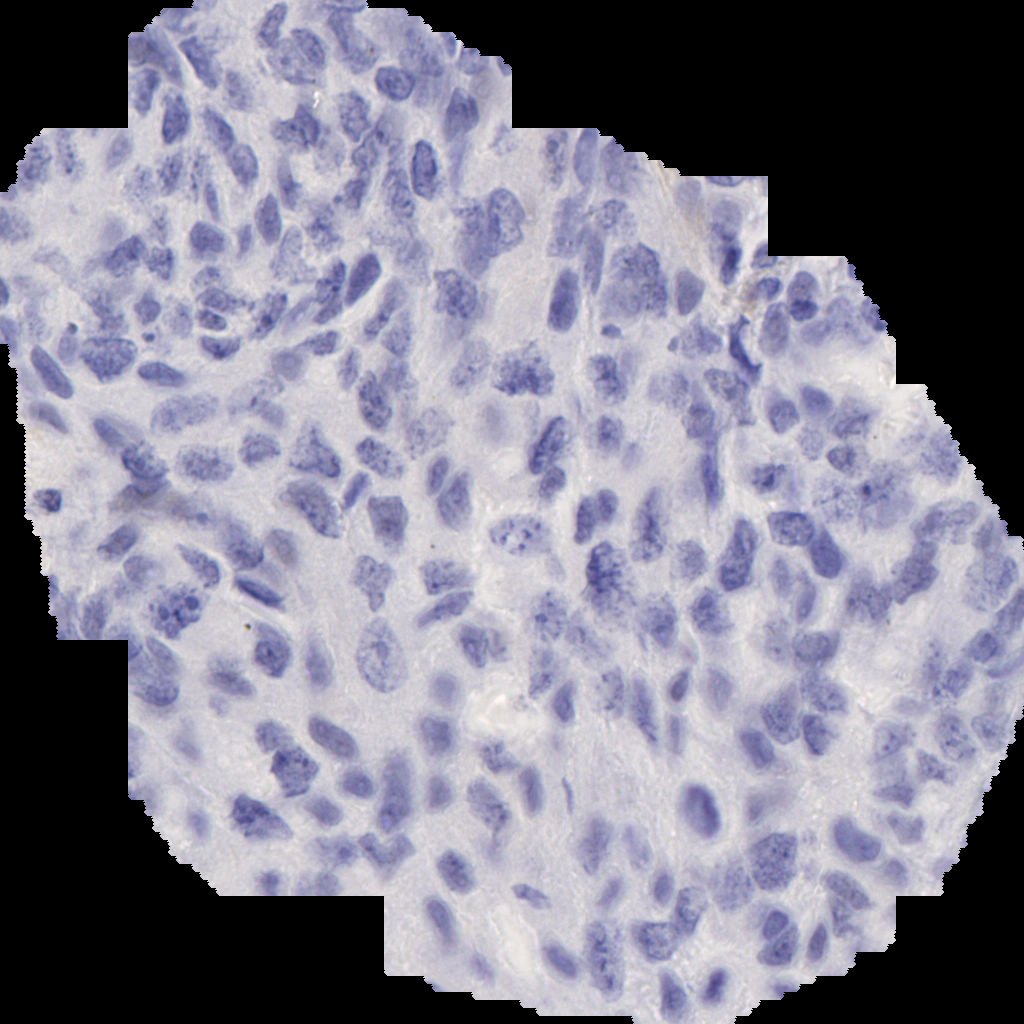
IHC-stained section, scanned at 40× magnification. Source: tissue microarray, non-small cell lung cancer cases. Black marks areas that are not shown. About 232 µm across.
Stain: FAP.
Tumor cells.